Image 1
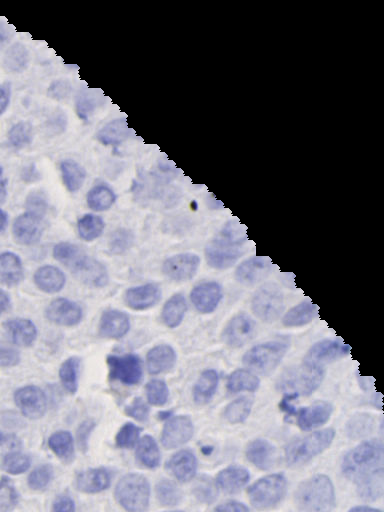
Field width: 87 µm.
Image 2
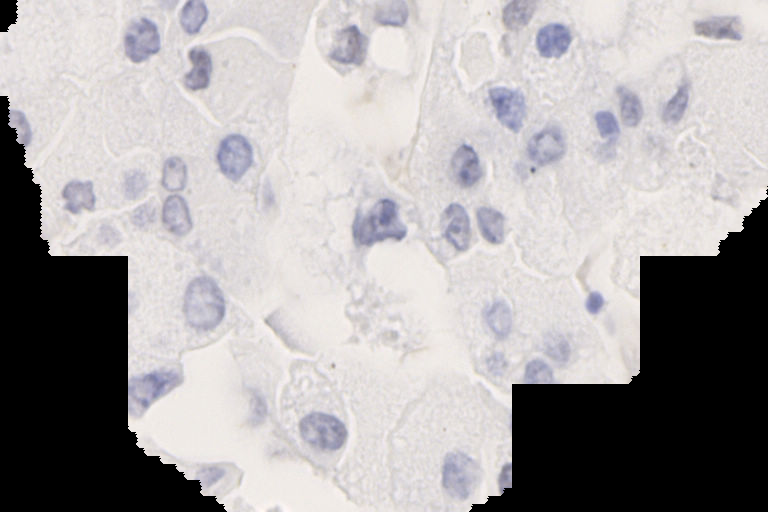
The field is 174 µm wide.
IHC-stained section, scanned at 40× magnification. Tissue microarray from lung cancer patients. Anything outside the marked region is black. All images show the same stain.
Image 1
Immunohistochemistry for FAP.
Tumor cells.
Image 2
The region was marked as tumor cells.